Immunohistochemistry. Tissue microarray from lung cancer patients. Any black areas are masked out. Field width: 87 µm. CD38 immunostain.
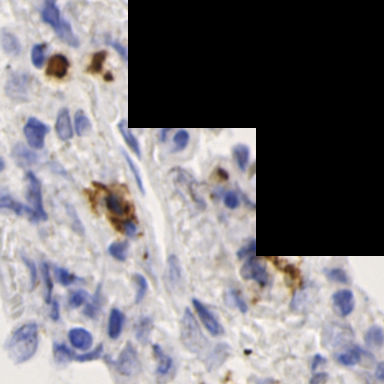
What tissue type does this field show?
Alveolar tissue.